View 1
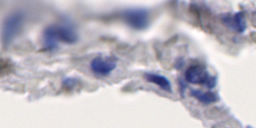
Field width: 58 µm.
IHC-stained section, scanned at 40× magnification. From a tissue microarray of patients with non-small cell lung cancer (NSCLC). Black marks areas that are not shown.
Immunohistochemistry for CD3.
The region was marked as alveolar tissue.
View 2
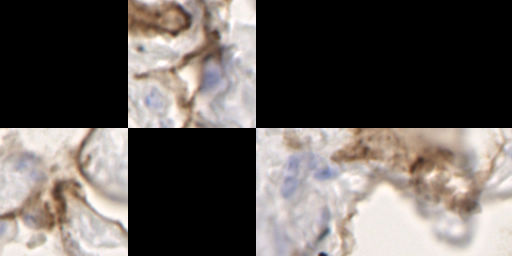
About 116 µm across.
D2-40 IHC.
Alveolar tissue.
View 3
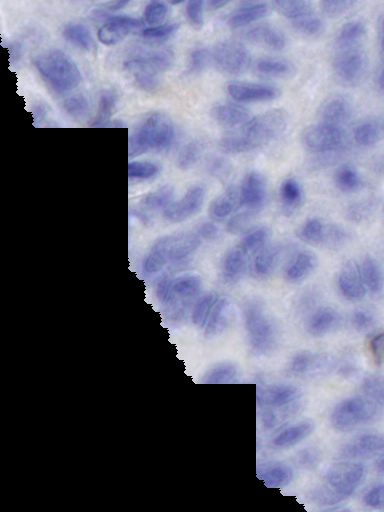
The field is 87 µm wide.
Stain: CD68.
Tissue type: tumor.
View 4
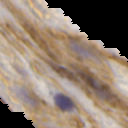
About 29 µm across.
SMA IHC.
The region was marked as stroma.